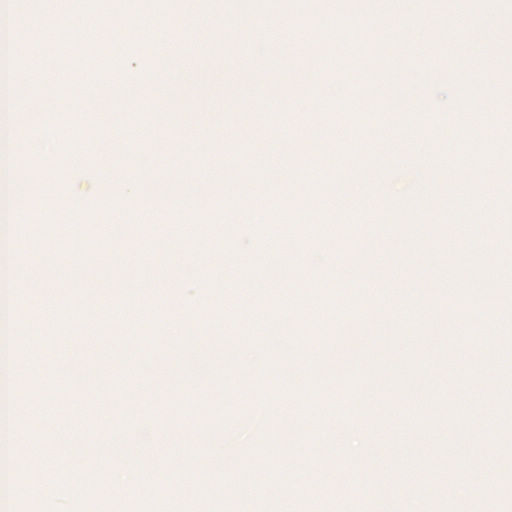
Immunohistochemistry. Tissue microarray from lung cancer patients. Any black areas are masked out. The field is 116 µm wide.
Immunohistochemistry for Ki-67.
Labeled "background".